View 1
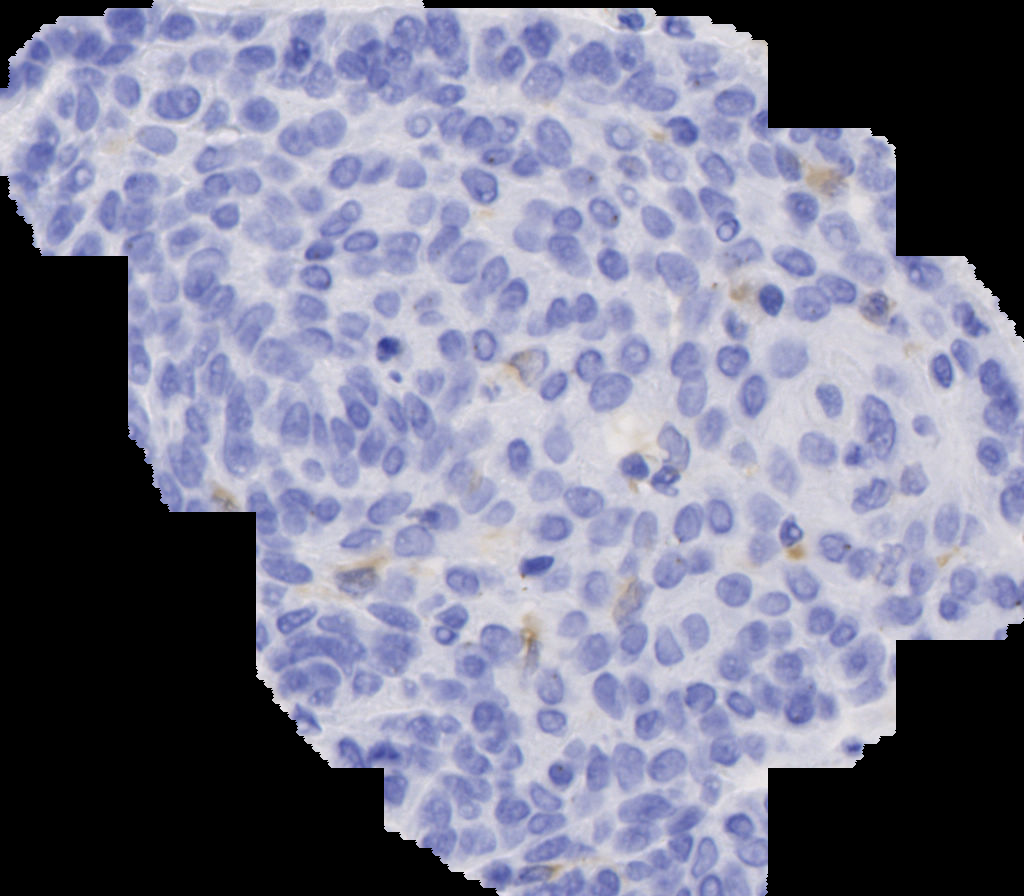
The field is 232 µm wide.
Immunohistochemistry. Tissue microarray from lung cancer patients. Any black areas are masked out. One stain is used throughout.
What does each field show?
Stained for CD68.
Tumor tissue.
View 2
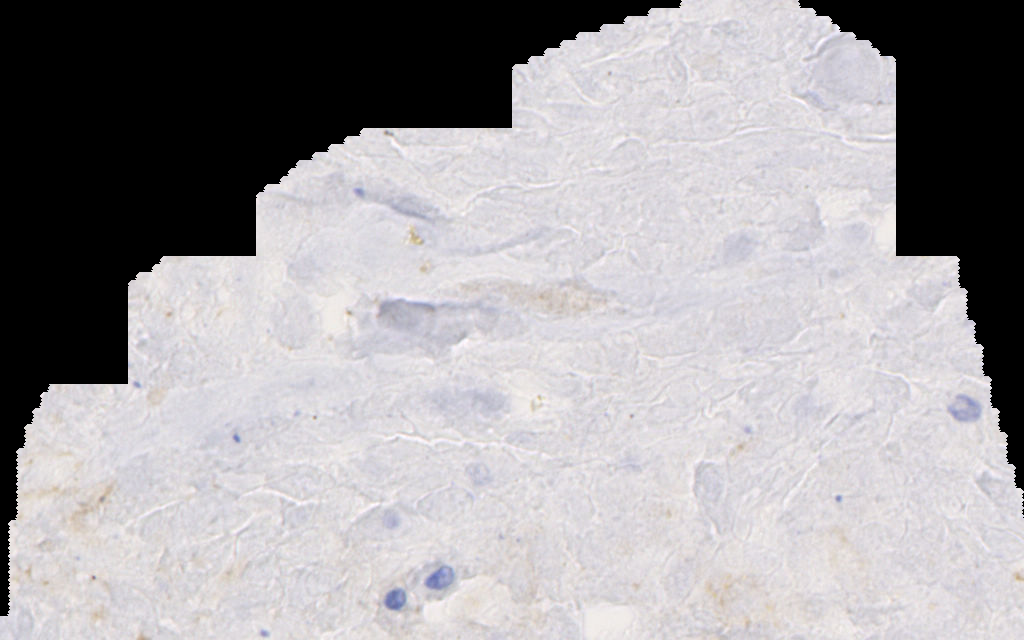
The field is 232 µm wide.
Necrotic tissue.